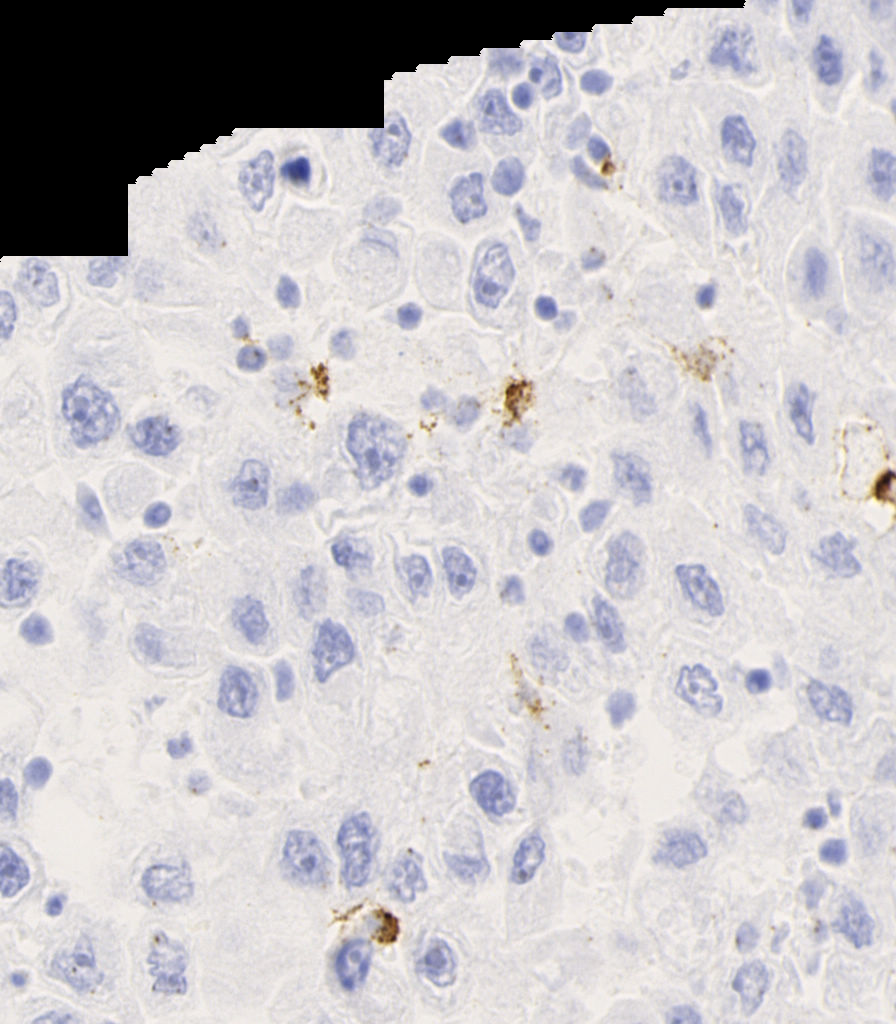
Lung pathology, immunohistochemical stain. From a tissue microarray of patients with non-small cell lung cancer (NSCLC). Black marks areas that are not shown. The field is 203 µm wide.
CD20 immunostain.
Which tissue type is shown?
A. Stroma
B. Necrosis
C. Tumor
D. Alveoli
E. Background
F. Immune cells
C. Tumor